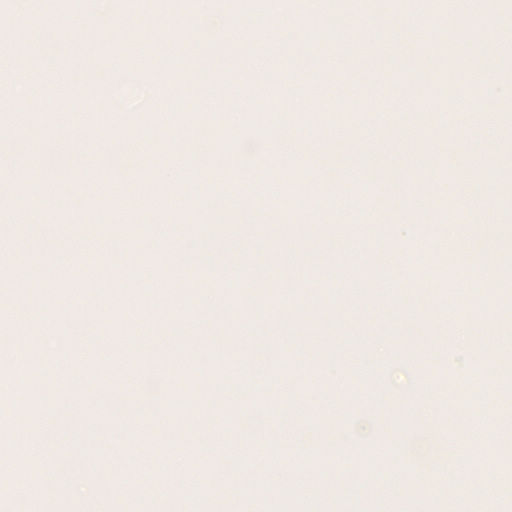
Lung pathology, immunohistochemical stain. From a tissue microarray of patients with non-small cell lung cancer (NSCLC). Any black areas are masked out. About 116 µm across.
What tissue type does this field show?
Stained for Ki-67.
Background.